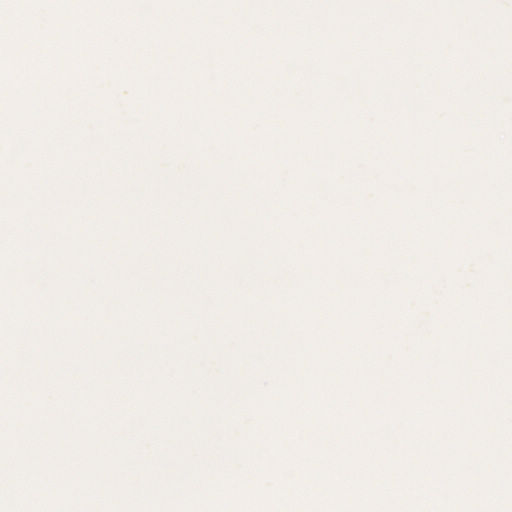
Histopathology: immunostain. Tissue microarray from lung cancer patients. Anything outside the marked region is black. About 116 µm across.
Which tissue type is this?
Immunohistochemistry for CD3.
Background.